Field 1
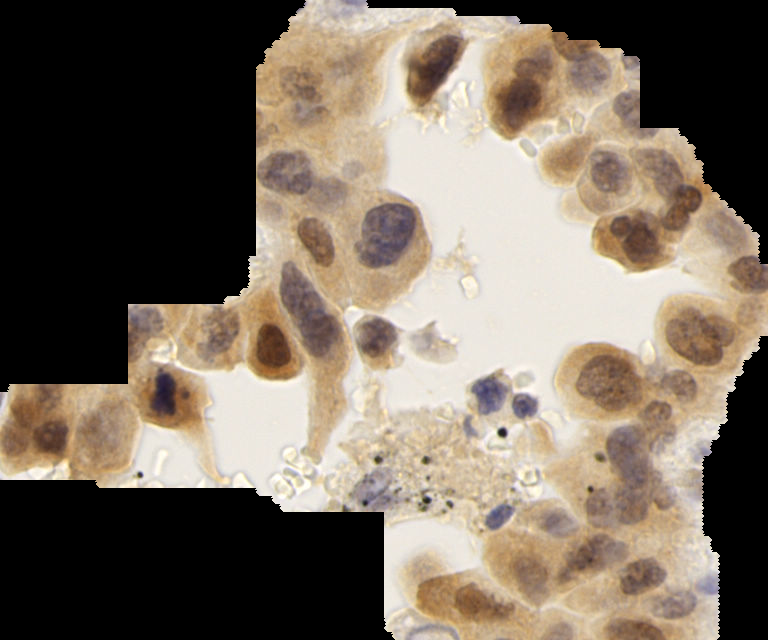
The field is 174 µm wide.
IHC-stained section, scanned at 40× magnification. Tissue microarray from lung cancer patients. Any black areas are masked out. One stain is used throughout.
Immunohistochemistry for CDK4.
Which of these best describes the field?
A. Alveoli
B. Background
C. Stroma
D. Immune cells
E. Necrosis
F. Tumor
F. Tumor
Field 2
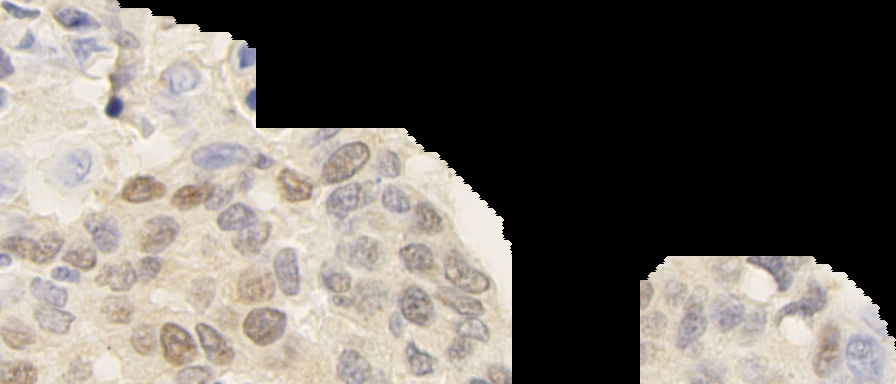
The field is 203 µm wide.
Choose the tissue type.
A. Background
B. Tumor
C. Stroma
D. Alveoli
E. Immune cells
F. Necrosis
B. Tumor